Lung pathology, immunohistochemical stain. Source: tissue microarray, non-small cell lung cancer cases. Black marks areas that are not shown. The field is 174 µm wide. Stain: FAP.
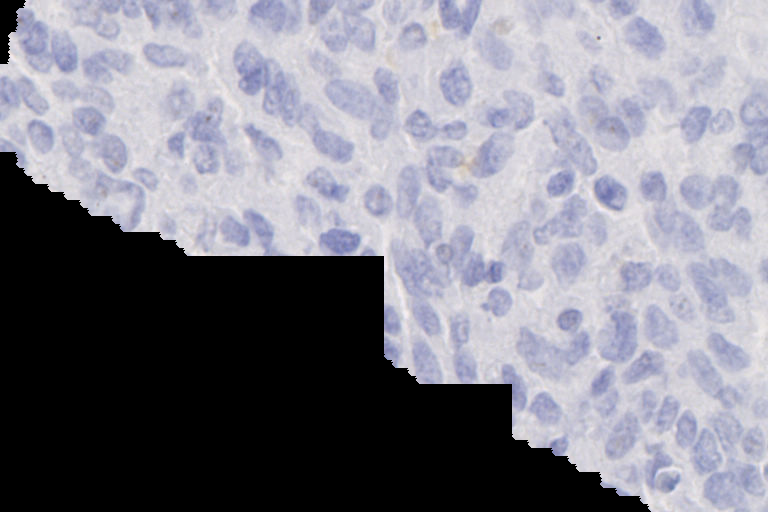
{"tissue": "tumor"}